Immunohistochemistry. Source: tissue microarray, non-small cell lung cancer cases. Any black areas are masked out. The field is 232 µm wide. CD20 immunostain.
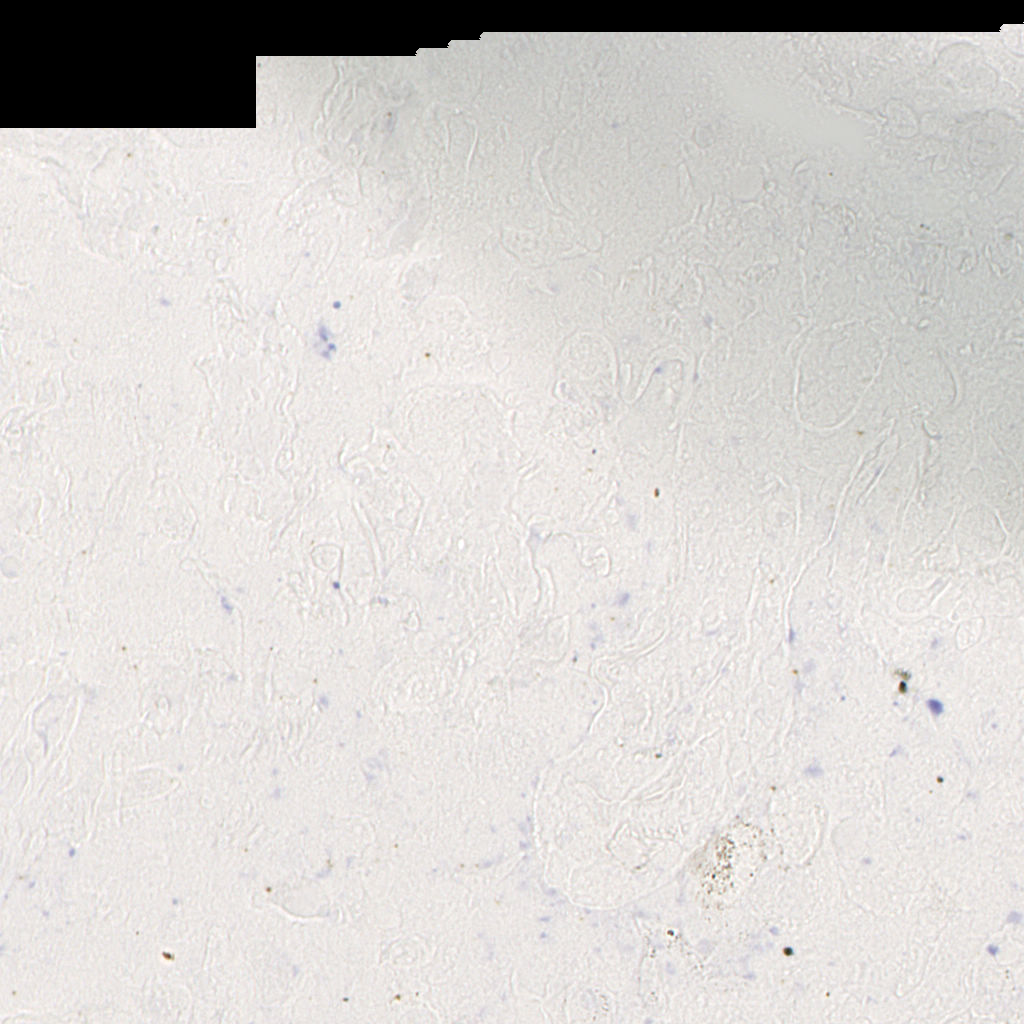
Predominantly necrosis.